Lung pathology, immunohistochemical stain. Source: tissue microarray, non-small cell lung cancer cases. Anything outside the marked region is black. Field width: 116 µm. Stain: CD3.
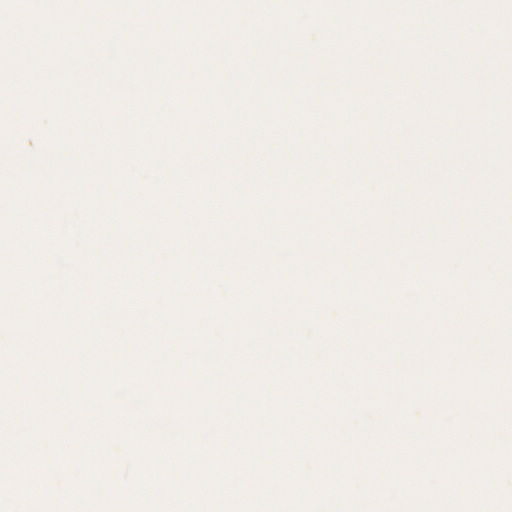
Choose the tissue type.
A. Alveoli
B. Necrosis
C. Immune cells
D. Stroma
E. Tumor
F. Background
F. Background